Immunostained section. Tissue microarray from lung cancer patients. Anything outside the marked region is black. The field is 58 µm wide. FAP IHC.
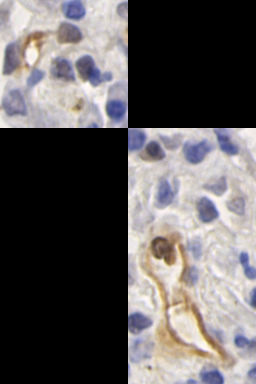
The region was marked as alveolar tissue.